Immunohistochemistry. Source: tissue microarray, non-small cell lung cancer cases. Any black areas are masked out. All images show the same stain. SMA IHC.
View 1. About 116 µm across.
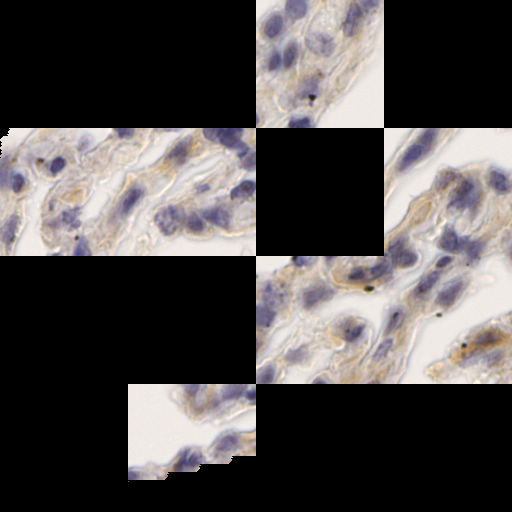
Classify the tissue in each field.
Alveoli.
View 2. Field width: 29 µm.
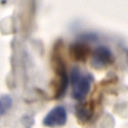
Alveoli.